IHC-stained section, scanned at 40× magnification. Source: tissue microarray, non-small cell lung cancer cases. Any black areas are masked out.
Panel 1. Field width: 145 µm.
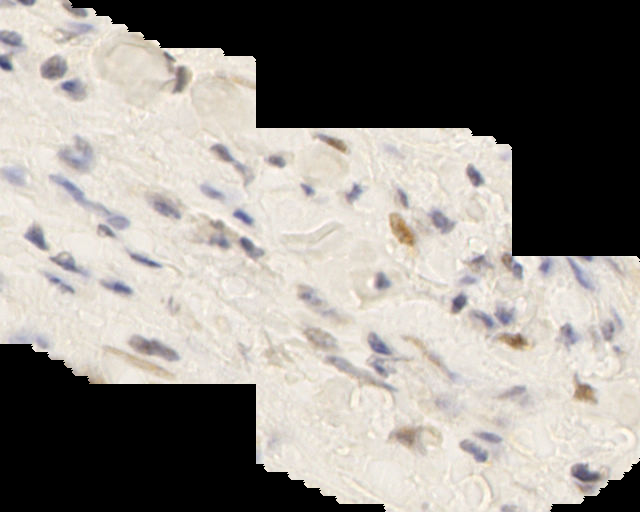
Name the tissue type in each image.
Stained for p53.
Stromal tissue.
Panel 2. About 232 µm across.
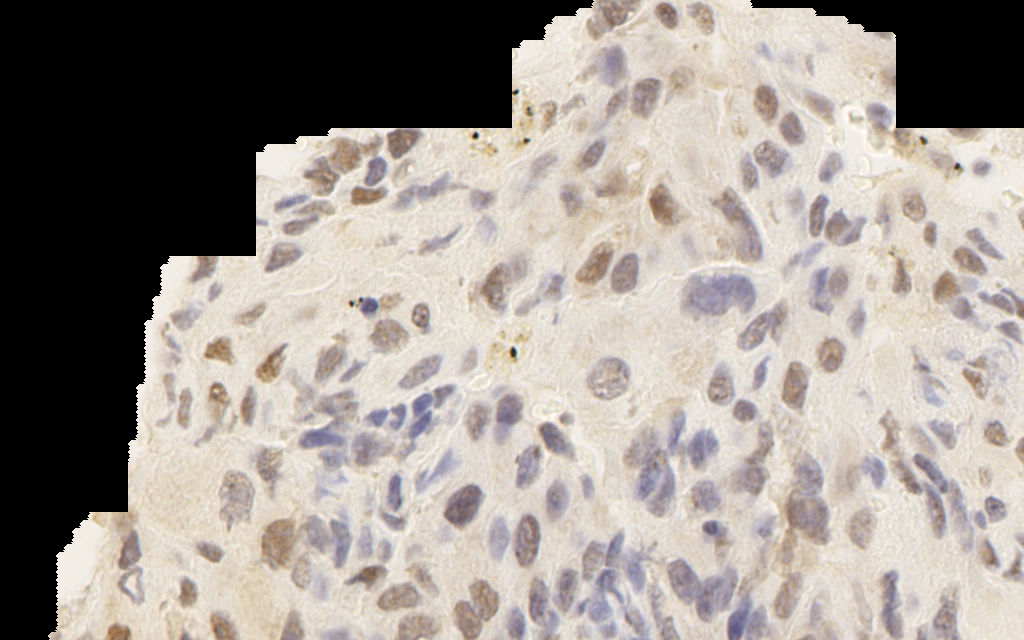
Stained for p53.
Tumor.
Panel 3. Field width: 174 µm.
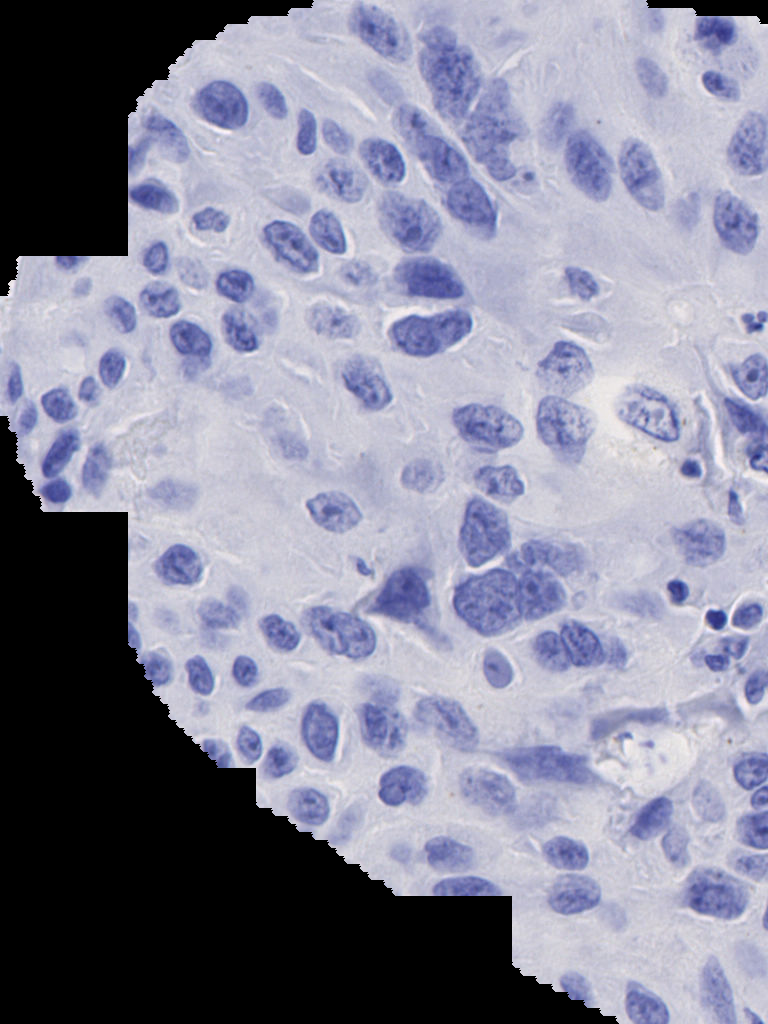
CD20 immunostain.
Tumor.
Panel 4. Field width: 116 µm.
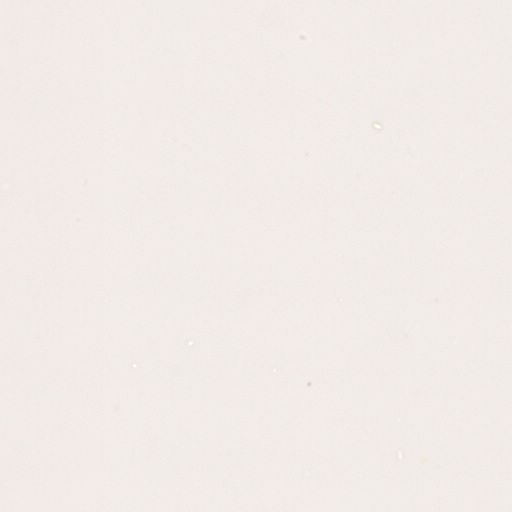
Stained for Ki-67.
Background.
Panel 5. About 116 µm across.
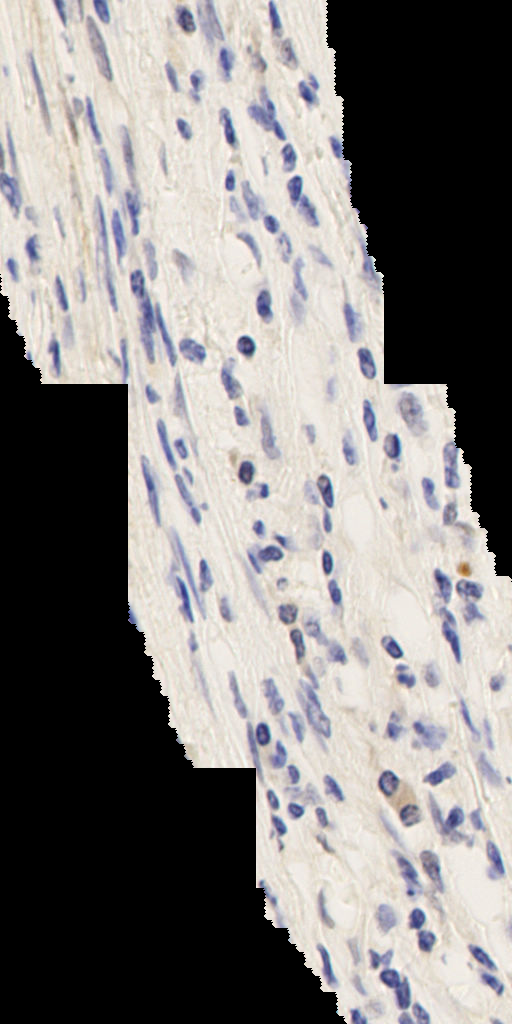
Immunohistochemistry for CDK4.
Stromal tissue.